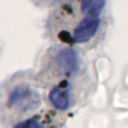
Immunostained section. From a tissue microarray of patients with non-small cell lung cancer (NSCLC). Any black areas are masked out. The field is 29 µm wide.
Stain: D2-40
Tissue: alveoli